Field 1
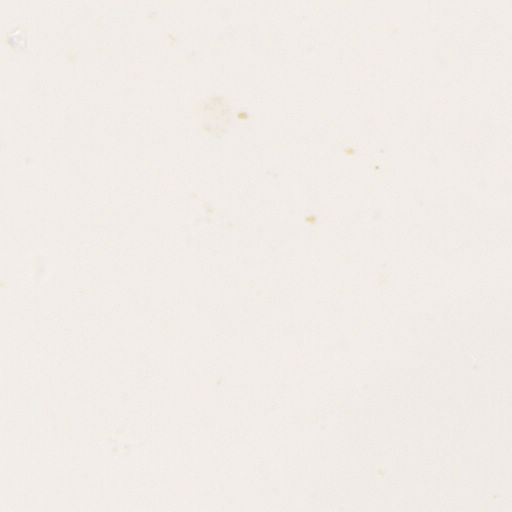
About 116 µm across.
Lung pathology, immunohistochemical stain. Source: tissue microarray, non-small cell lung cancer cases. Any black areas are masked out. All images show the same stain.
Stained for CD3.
Tissue type: background.
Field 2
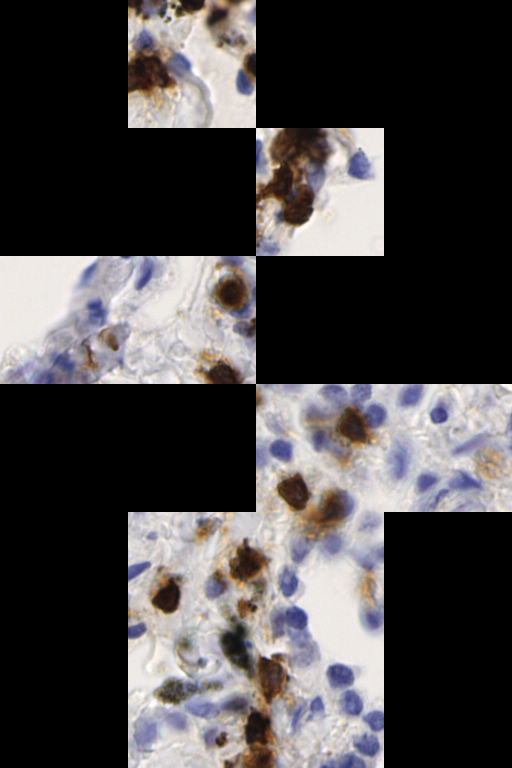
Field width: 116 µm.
The field consists mainly of alveolar tissue.
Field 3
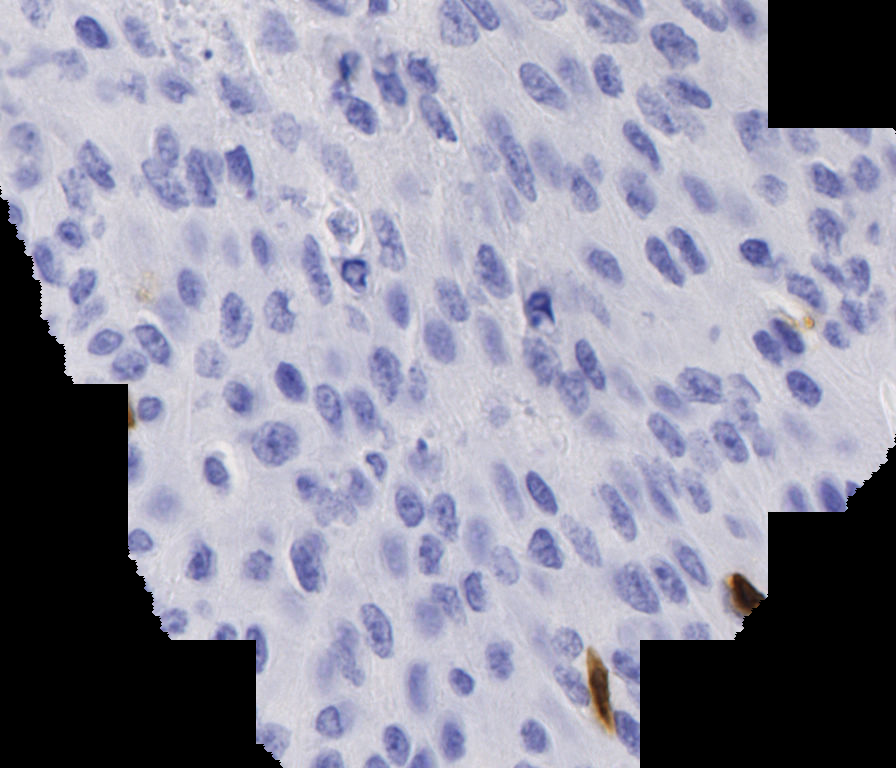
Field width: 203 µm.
Tissue type: tumor.
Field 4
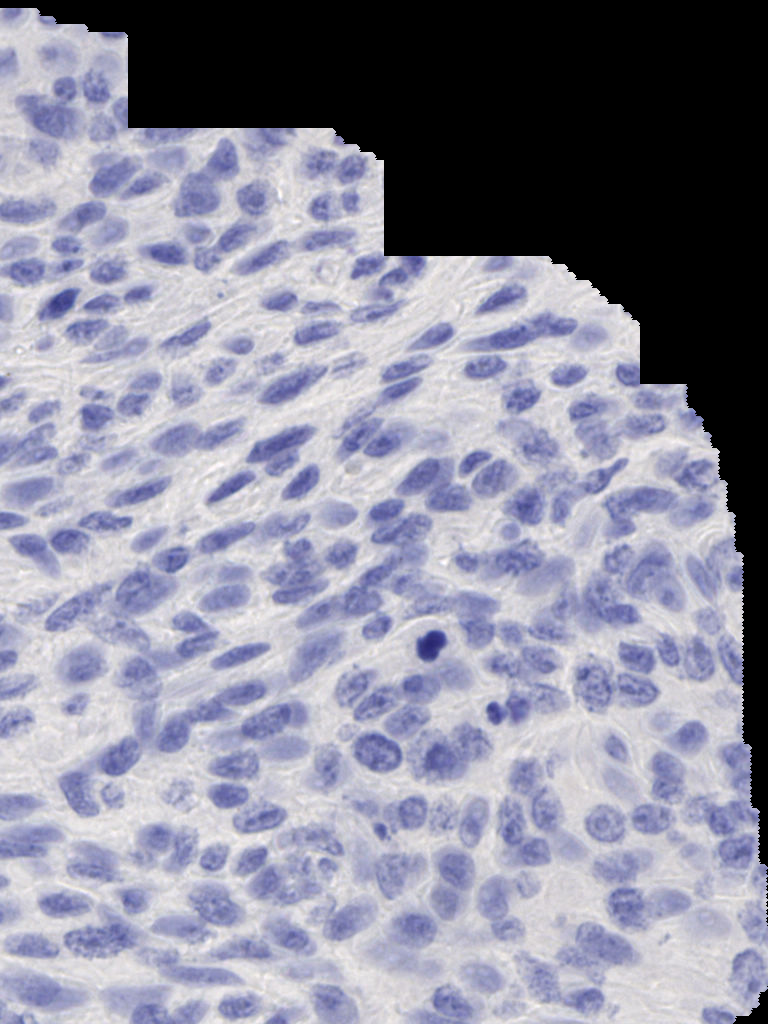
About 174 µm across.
The field consists mainly of tumor.
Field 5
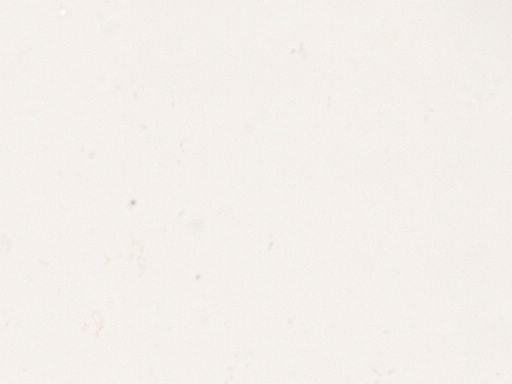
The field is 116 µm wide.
Background.
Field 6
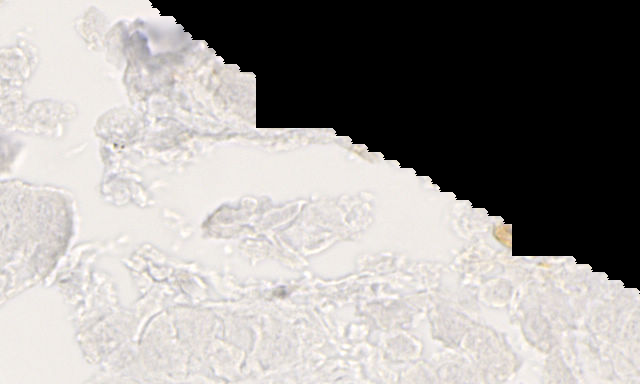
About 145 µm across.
The field consists mainly of necrosis.